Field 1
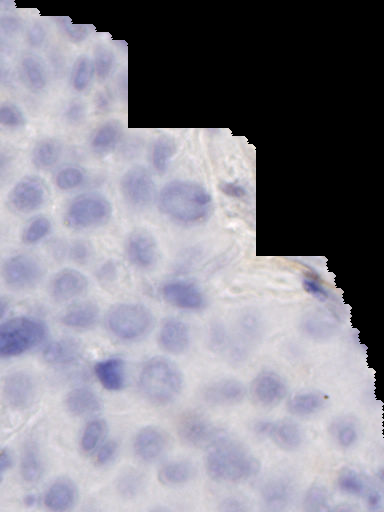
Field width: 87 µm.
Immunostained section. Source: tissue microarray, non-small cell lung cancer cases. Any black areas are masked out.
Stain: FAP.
Predominantly tumor tissue.
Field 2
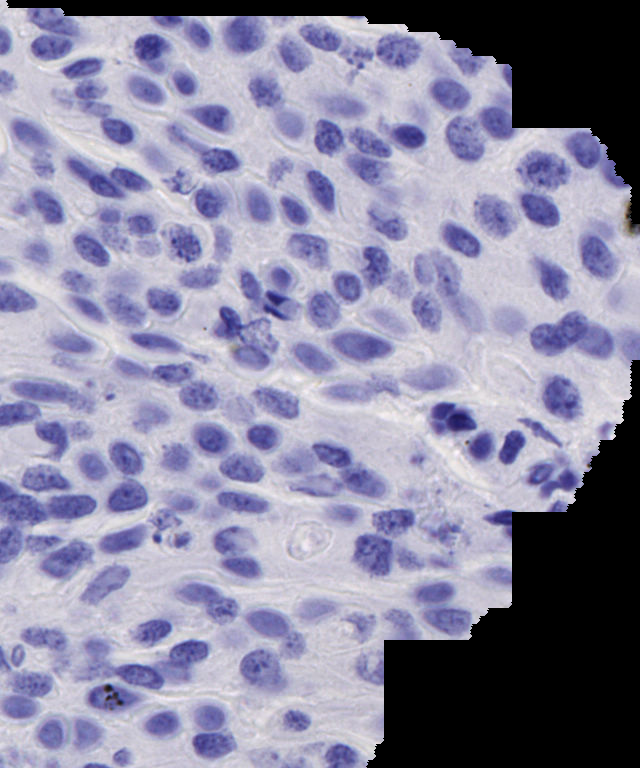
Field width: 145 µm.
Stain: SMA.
Tumor tissue.
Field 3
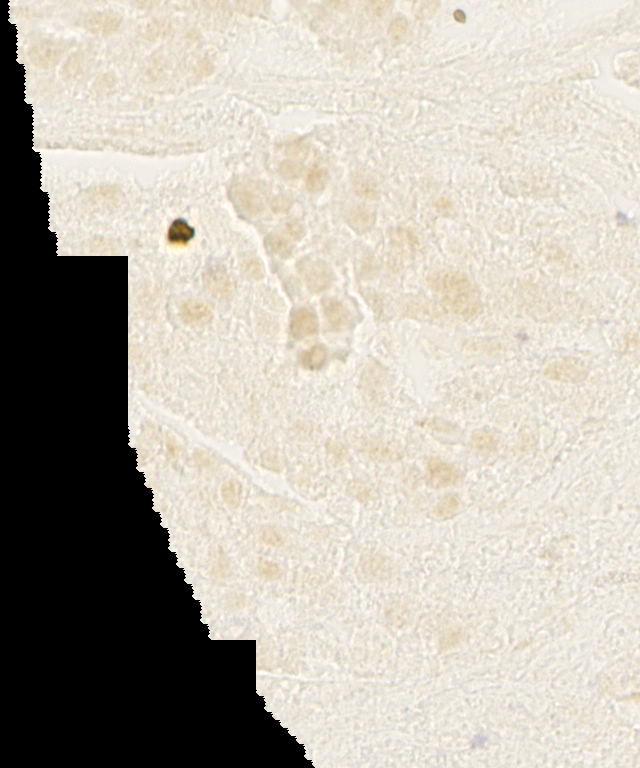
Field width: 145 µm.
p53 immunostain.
The region was marked as necrotic tissue.